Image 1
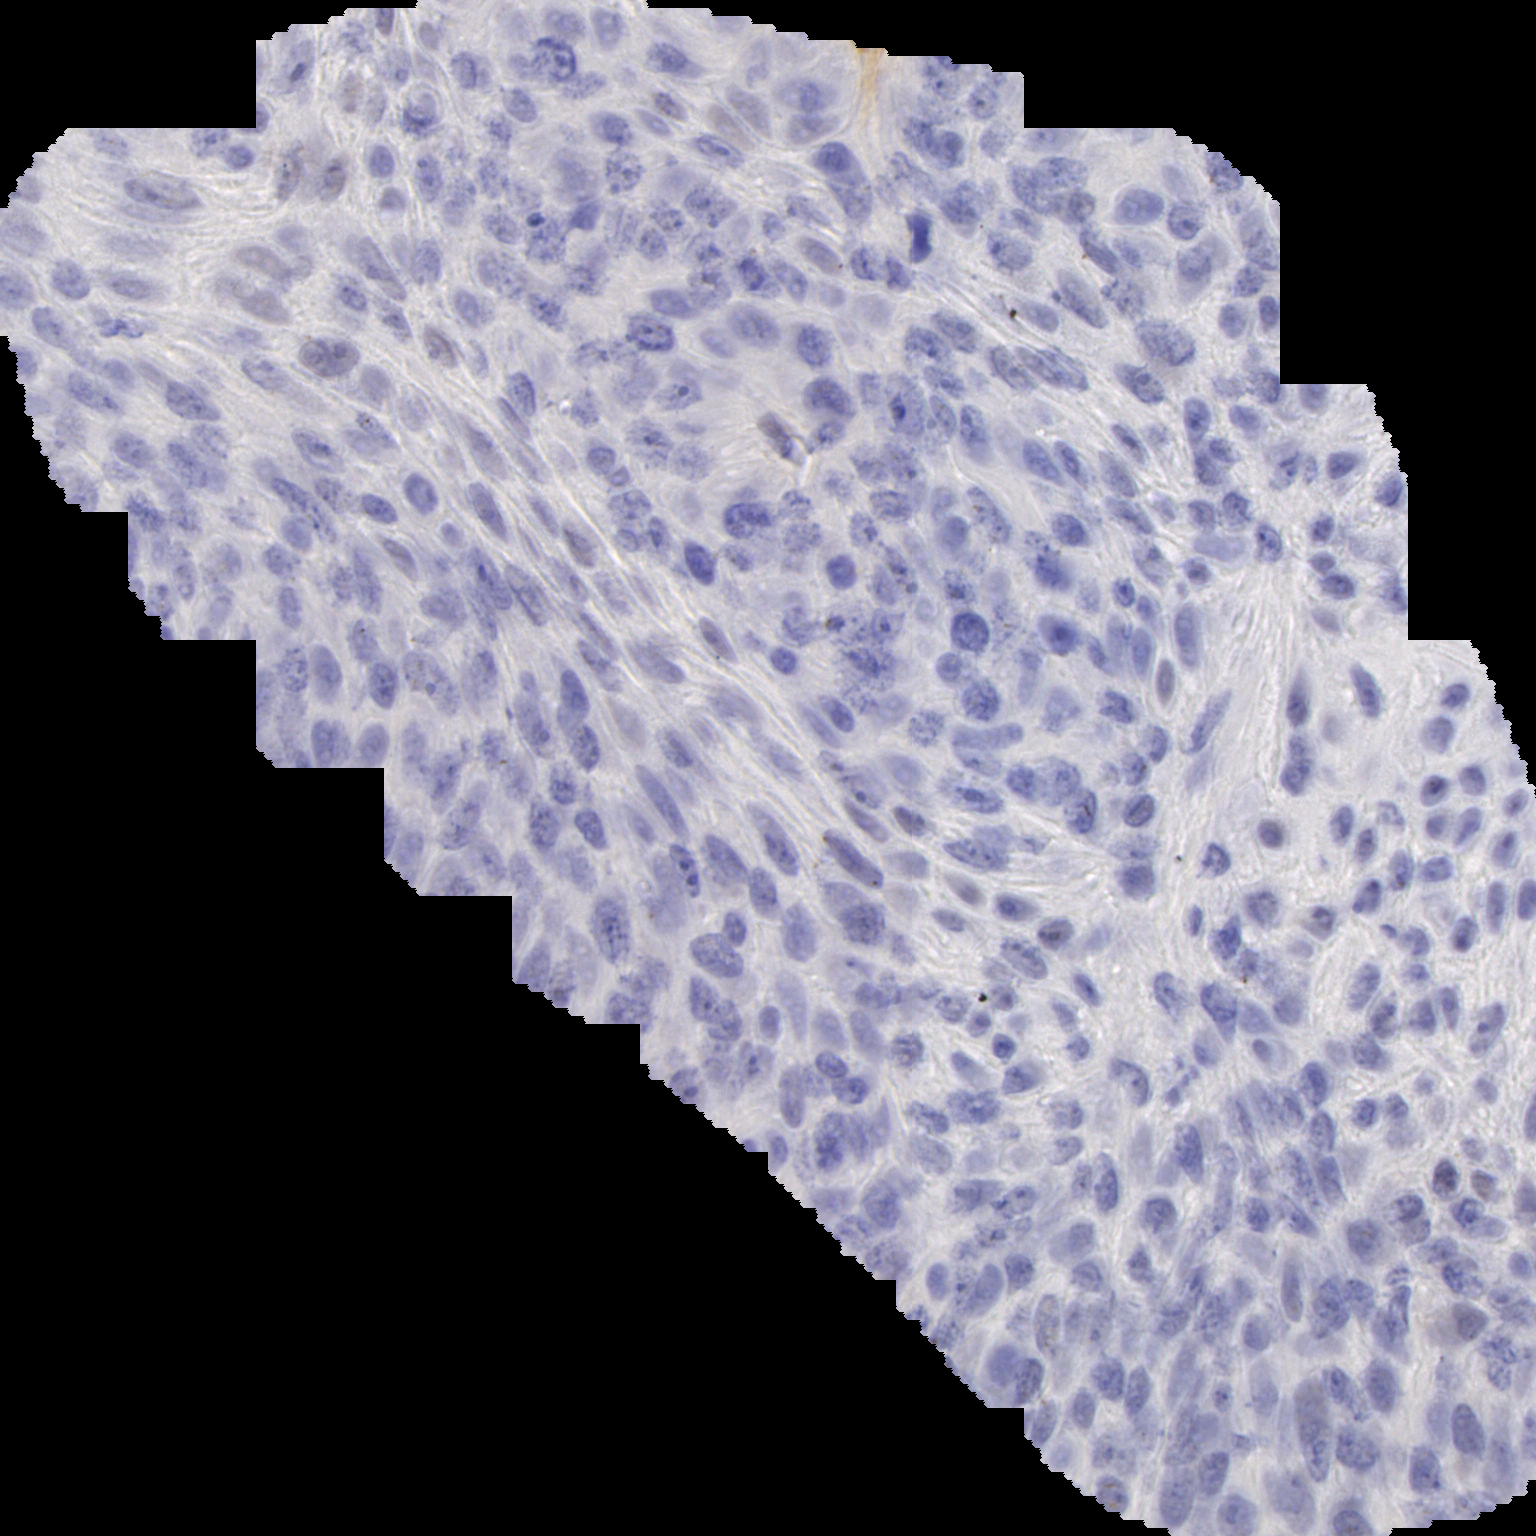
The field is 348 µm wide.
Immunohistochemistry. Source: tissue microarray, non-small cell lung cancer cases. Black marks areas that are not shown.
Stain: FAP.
{"tissue": "tumor"}
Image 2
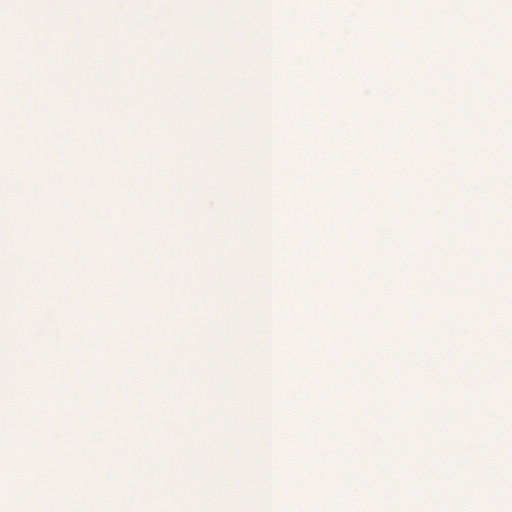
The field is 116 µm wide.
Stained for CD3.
{"tissue": "background"}